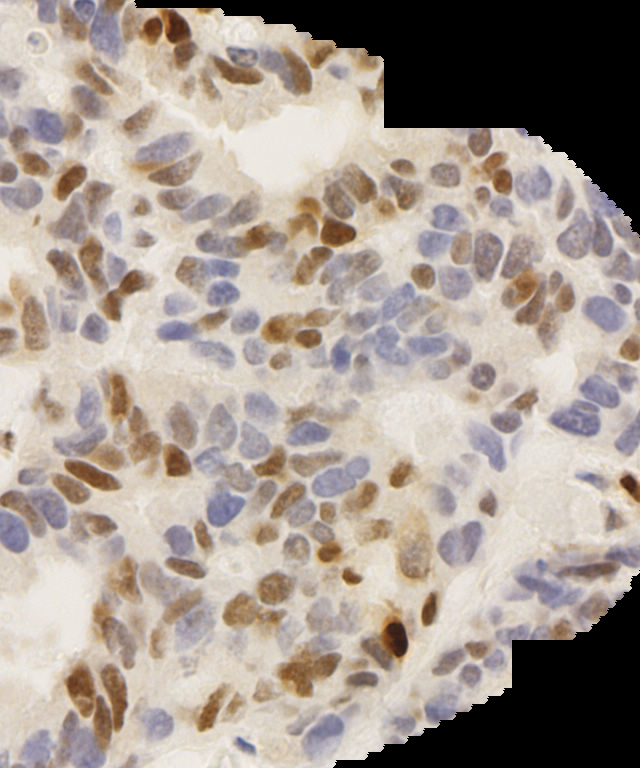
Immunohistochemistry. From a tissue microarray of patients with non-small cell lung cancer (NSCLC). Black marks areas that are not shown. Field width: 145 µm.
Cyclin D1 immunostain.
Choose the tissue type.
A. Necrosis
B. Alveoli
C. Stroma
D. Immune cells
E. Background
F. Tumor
F. Tumor